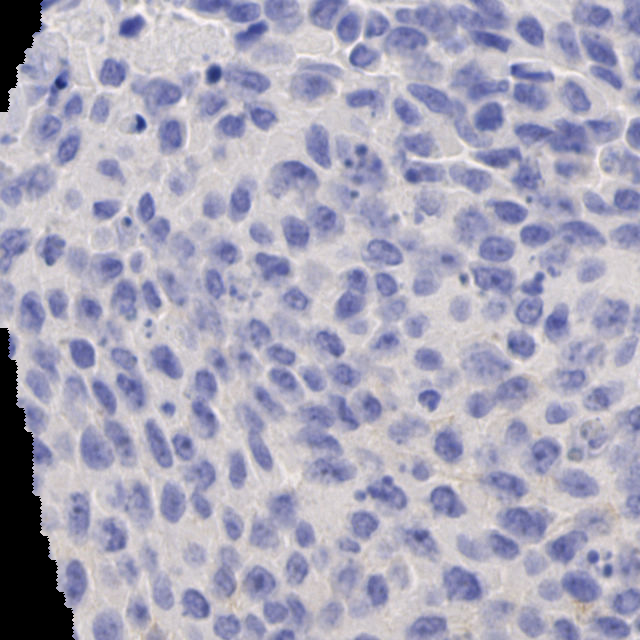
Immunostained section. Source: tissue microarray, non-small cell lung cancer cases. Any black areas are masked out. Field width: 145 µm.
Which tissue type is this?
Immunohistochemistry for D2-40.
Tumor tissue.